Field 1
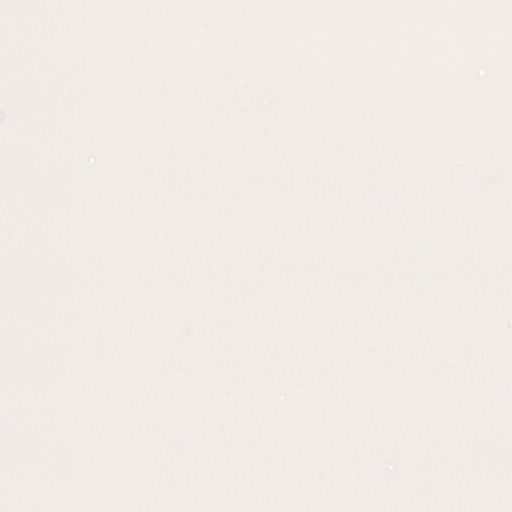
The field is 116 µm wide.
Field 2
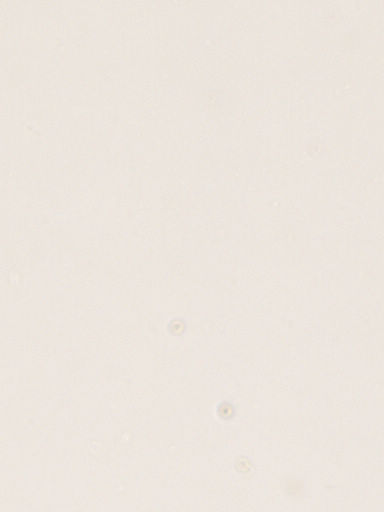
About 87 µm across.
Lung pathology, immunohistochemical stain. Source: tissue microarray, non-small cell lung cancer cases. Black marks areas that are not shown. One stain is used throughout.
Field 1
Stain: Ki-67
Tissue: background
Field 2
Tissue: background